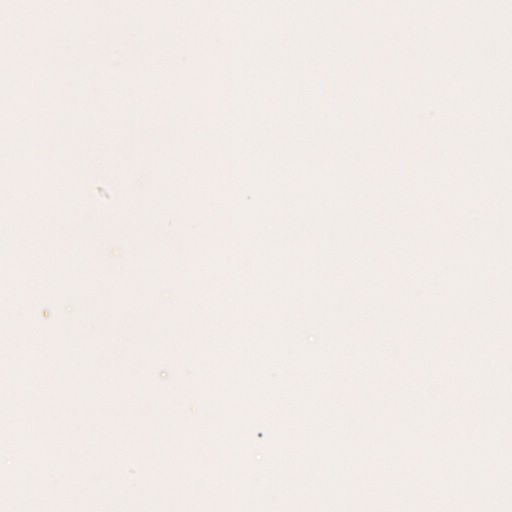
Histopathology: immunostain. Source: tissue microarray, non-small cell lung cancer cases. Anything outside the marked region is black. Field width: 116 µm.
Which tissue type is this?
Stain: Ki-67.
Background.